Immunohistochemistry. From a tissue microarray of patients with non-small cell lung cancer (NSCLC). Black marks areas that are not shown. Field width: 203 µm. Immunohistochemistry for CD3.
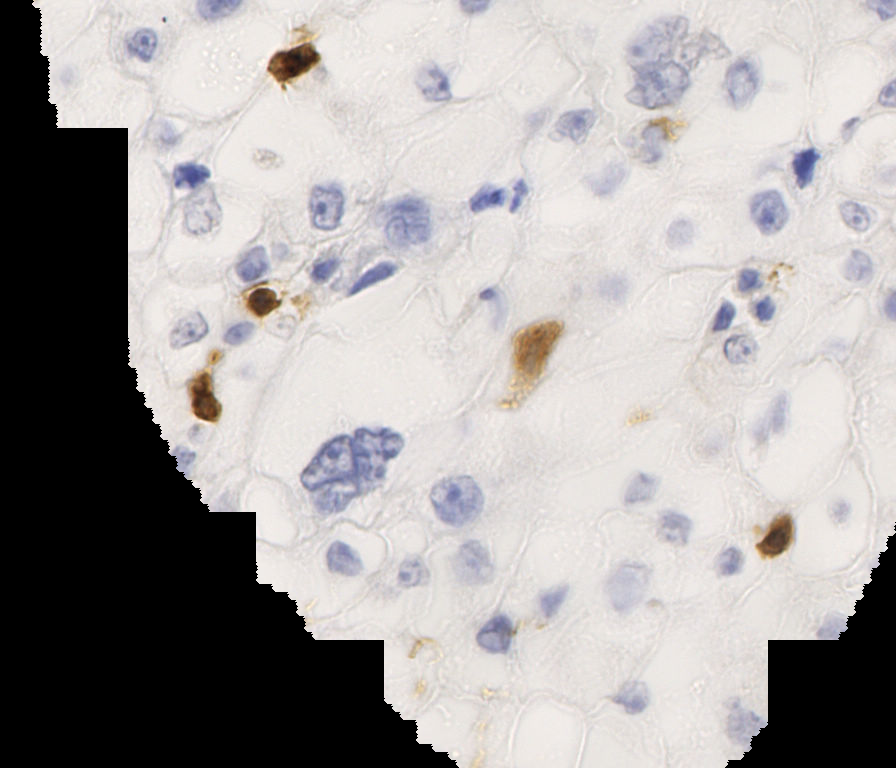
Tissue type: tumor tissue.